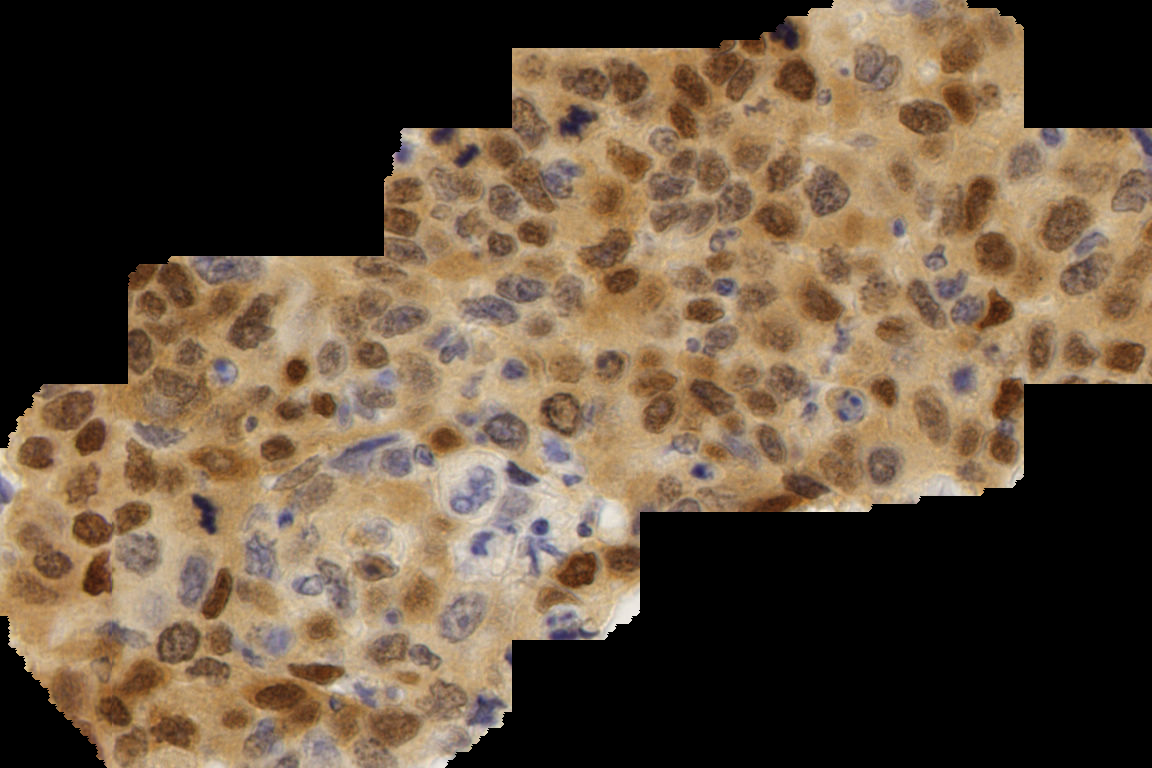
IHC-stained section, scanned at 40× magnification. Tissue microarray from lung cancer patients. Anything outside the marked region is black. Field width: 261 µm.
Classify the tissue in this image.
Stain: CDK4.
Tumor cells.